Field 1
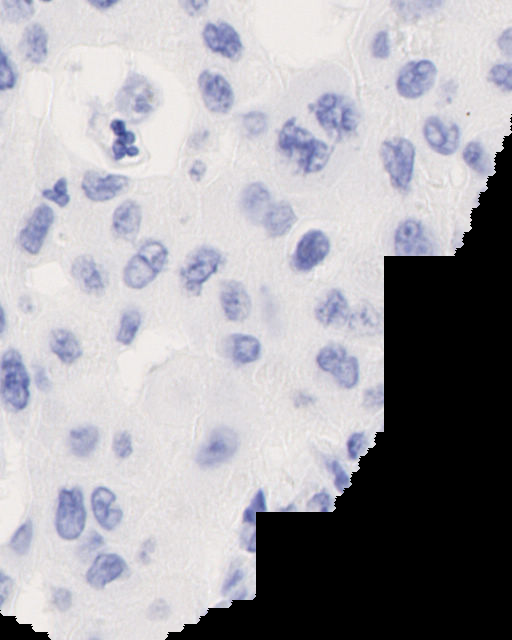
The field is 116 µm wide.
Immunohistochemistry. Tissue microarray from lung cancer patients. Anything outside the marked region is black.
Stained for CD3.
{"tissue": "tumor"}
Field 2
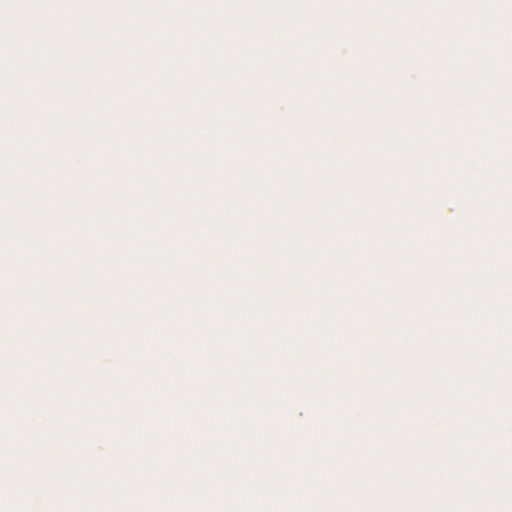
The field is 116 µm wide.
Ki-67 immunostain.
{"tissue": "background"}
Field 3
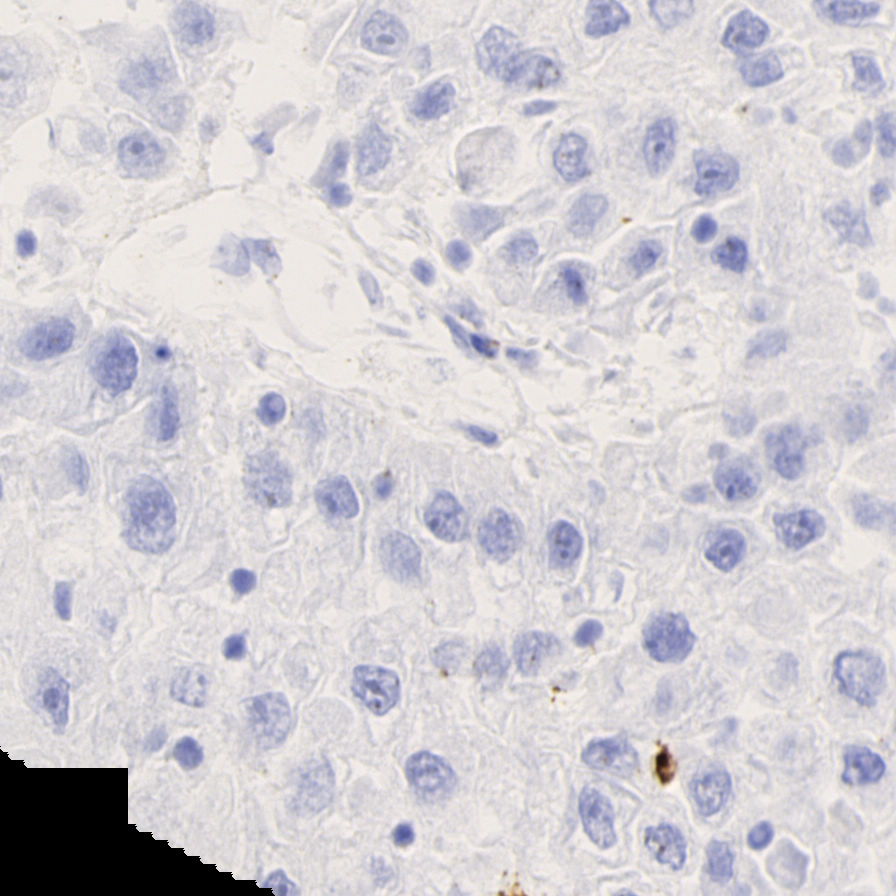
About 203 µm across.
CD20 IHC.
{"tissue": "tumor"}